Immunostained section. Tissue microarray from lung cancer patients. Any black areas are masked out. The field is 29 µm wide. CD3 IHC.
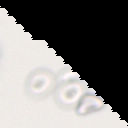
This field shows alveolar tissue.